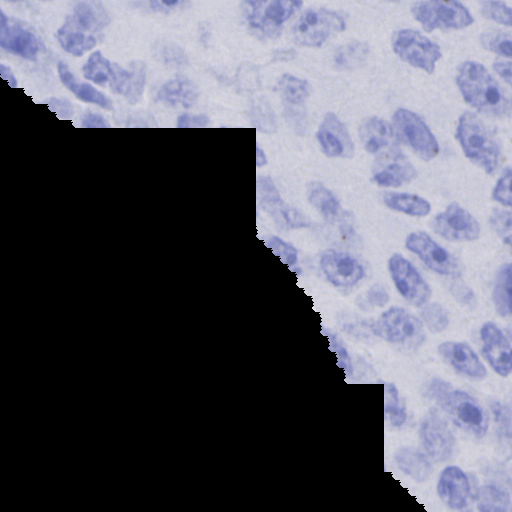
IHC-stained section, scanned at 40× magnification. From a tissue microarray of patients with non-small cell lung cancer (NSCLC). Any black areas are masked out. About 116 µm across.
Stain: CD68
Tissue: tumor